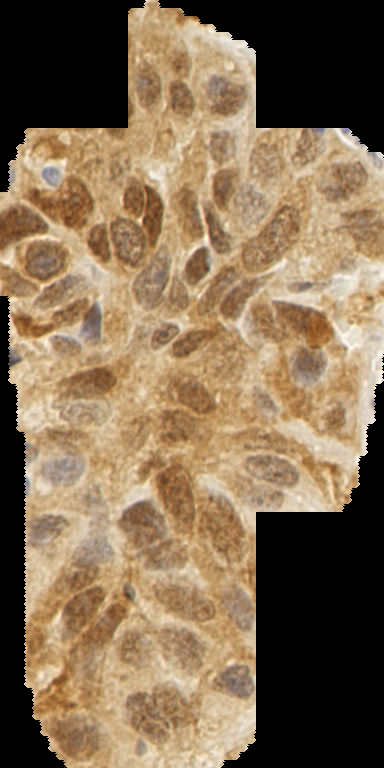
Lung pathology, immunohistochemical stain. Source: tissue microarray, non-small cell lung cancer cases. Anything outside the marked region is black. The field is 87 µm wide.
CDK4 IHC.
The region was marked as tumor cells.